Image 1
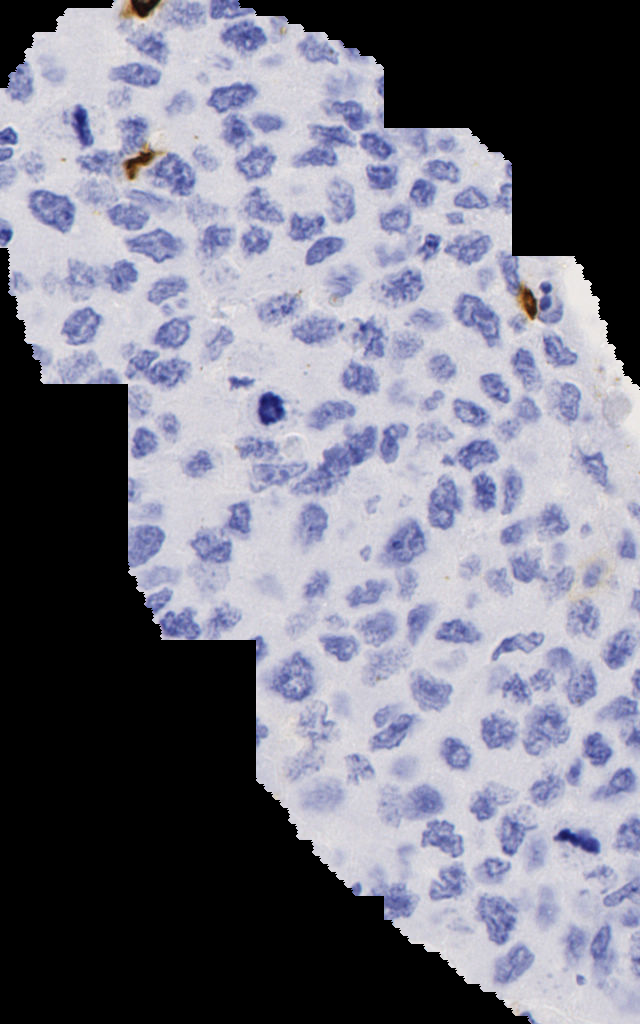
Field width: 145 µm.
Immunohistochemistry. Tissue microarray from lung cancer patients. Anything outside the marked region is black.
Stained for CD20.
Predominantly tumor cells.
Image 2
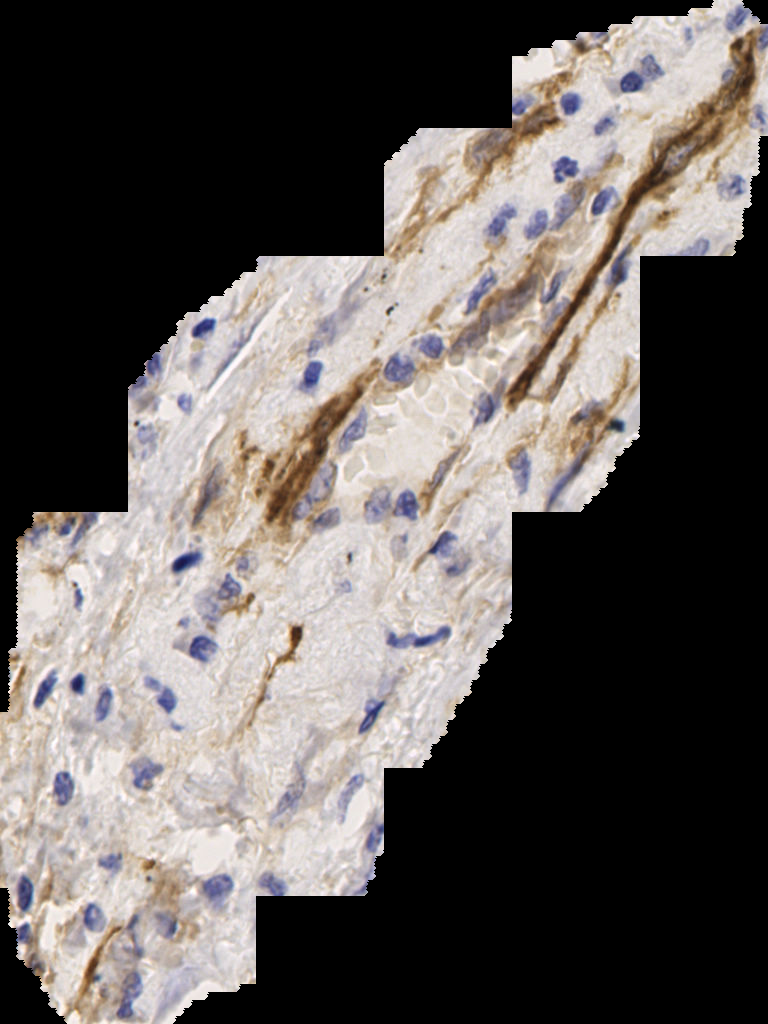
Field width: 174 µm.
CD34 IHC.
The region was marked as stromal tissue.